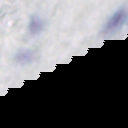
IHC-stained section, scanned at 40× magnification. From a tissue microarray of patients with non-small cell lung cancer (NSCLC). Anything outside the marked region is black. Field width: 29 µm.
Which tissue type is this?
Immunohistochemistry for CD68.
Alveolar tissue.